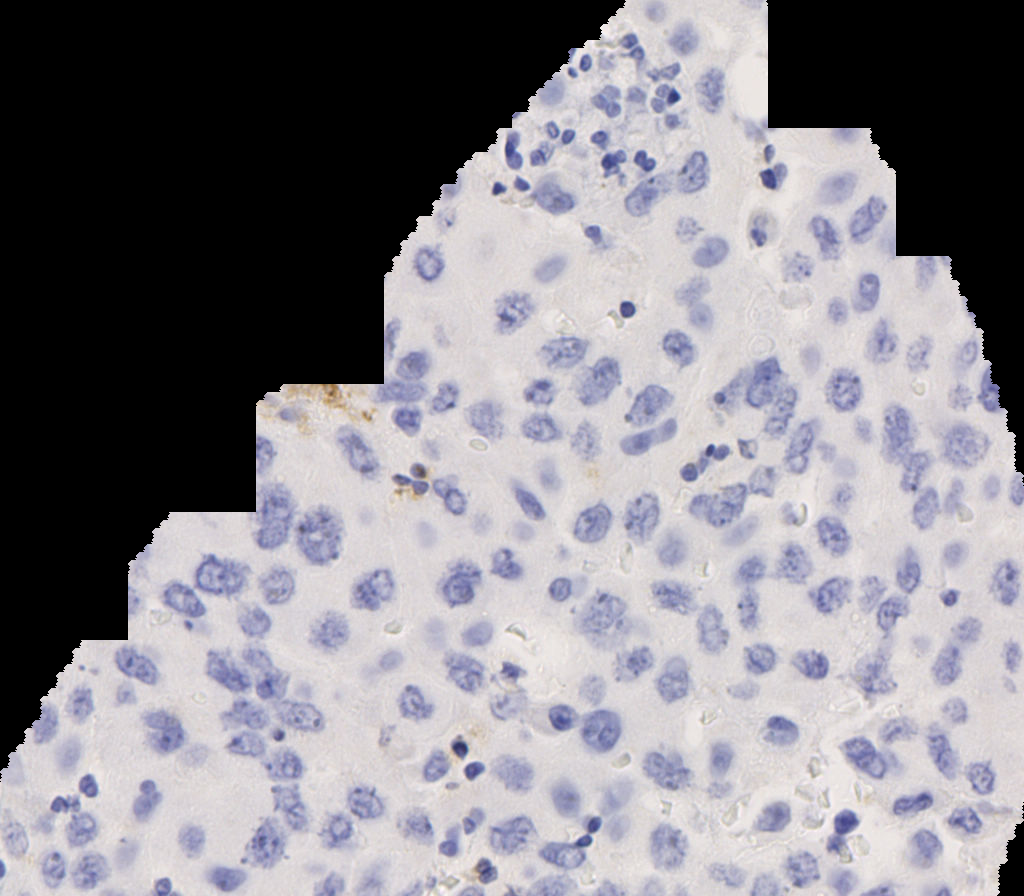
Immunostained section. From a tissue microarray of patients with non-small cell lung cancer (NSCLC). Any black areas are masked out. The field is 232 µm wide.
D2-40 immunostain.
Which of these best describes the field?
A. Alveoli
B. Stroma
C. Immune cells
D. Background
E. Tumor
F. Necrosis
E. Tumor